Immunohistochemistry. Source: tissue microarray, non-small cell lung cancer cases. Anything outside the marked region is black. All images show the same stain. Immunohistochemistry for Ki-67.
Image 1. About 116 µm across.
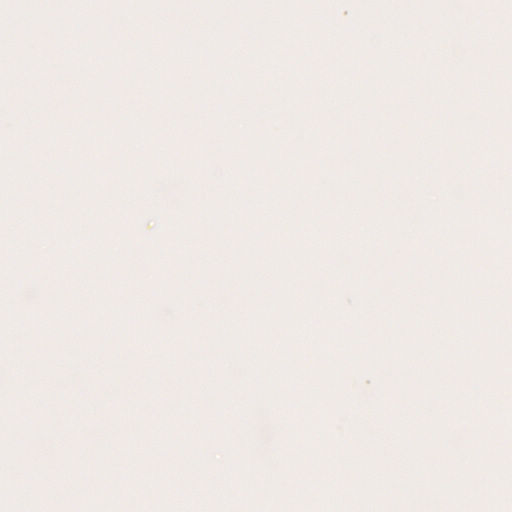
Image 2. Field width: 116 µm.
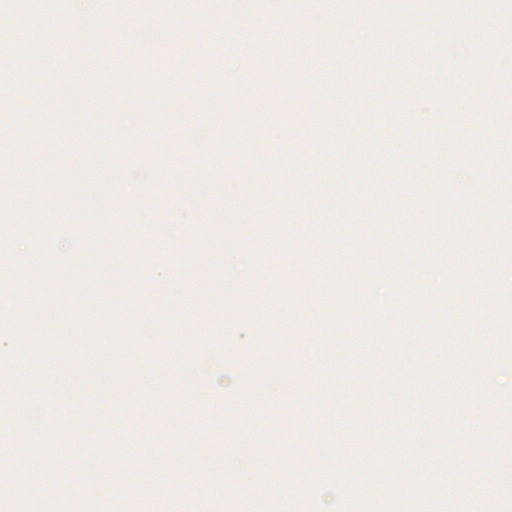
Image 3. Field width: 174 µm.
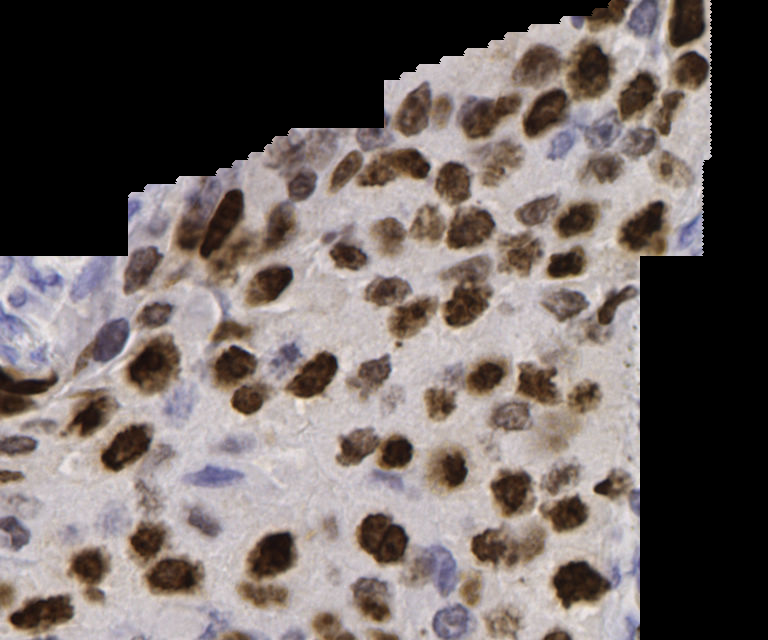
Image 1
Labeled "background".
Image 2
Background.
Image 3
The field consists mainly of tumor cells.